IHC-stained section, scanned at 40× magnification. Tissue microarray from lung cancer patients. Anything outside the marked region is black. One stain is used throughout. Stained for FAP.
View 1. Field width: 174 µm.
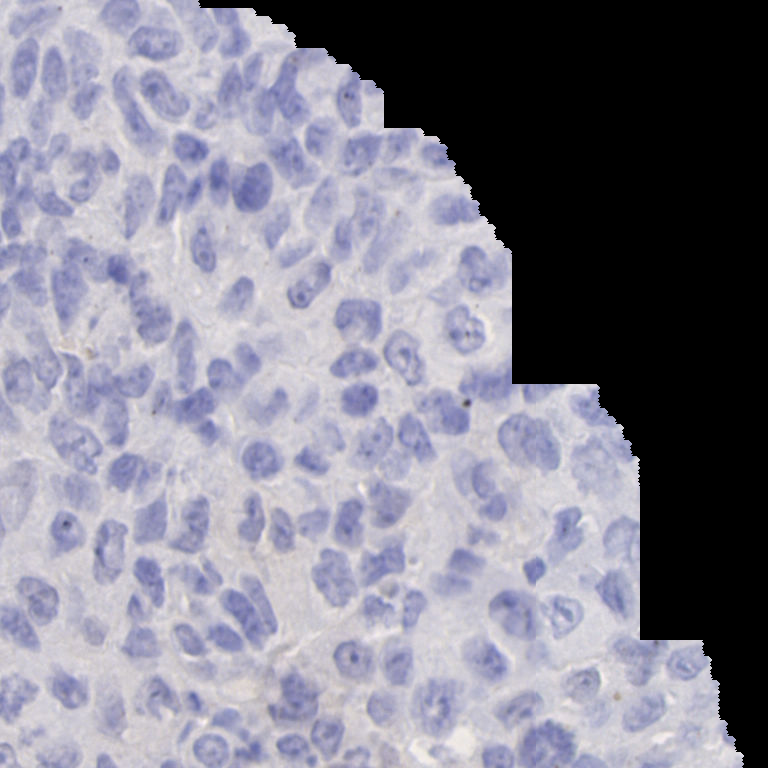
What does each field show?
Tumor tissue.
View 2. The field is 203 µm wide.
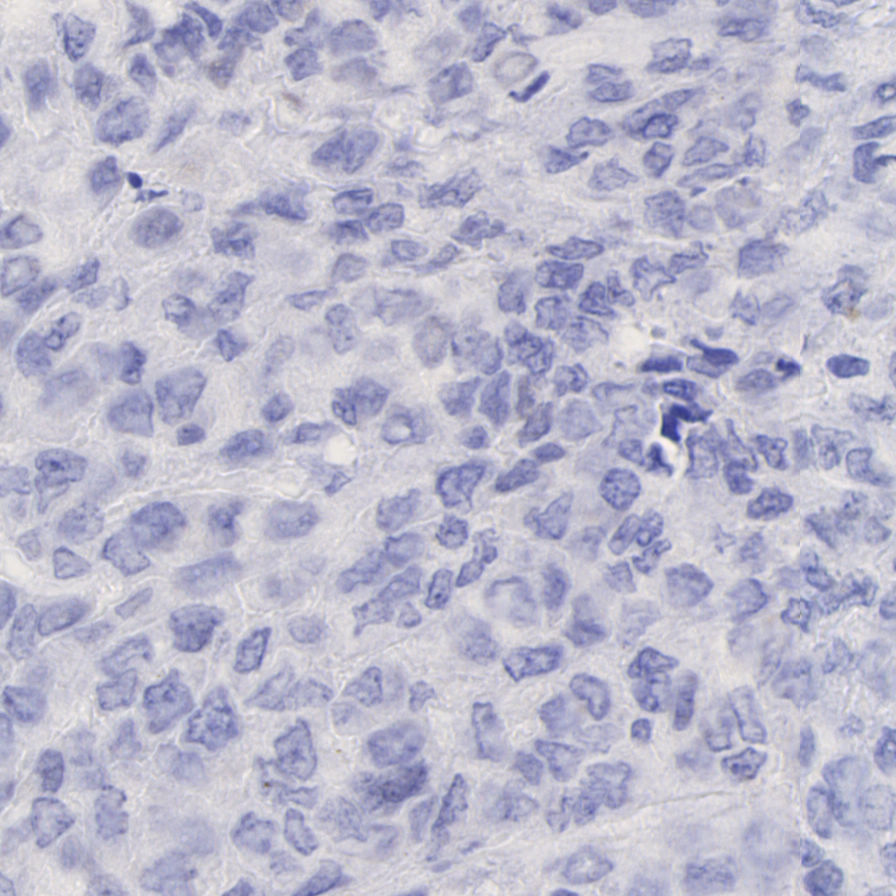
Tumor tissue.
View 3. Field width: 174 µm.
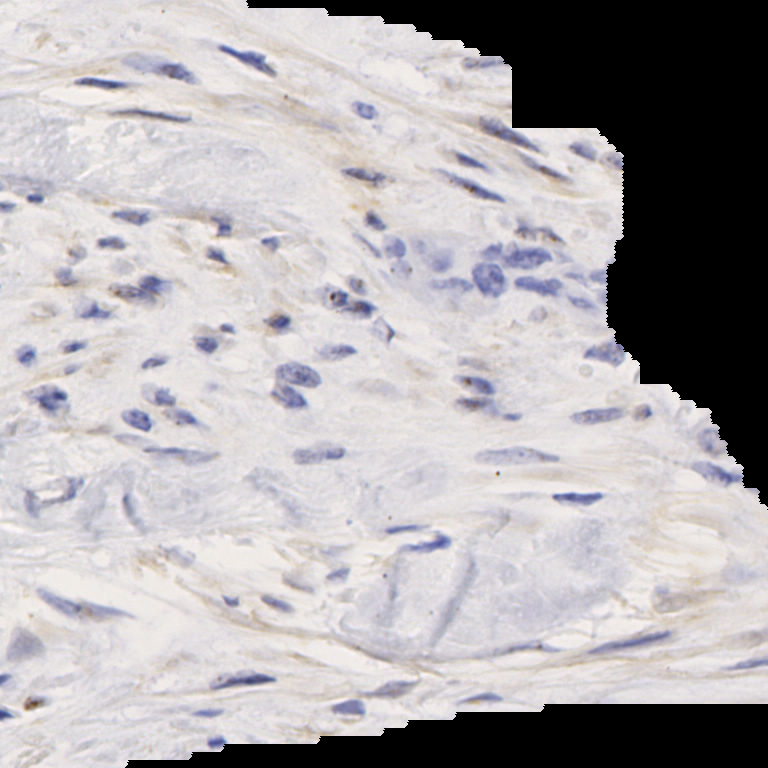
Stroma.